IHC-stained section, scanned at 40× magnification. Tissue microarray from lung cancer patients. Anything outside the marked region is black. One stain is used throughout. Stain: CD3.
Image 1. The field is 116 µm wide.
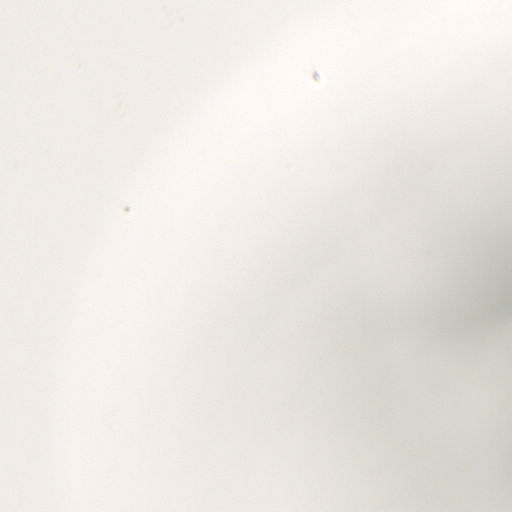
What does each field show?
Background.
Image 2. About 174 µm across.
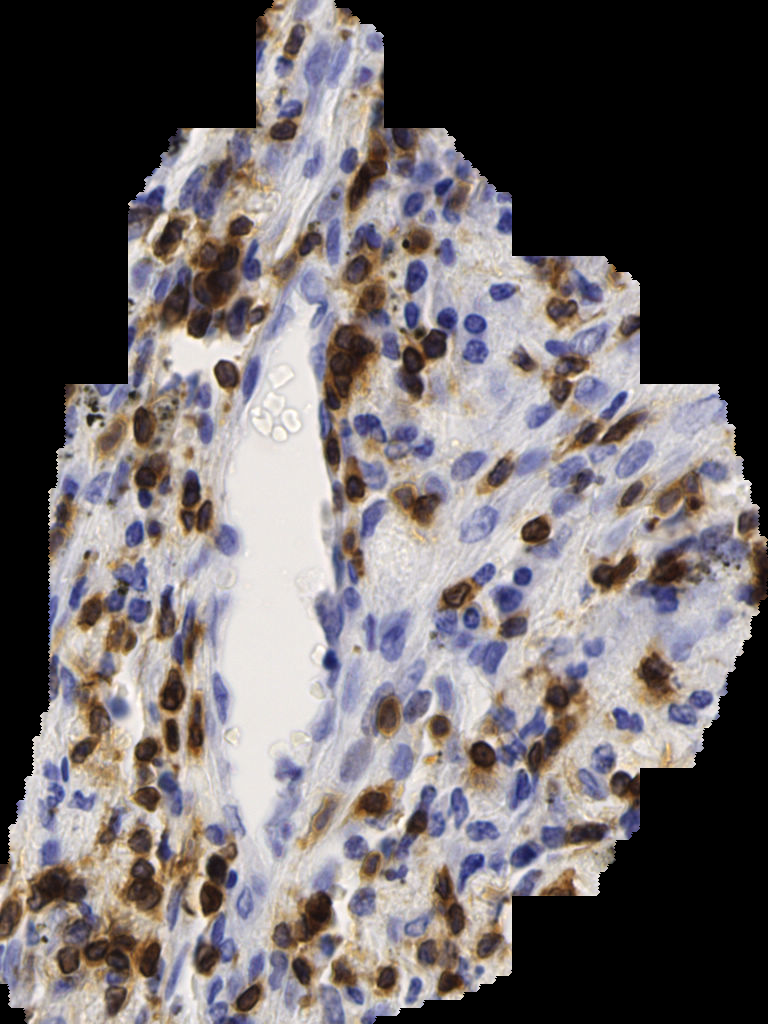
Immune cells.
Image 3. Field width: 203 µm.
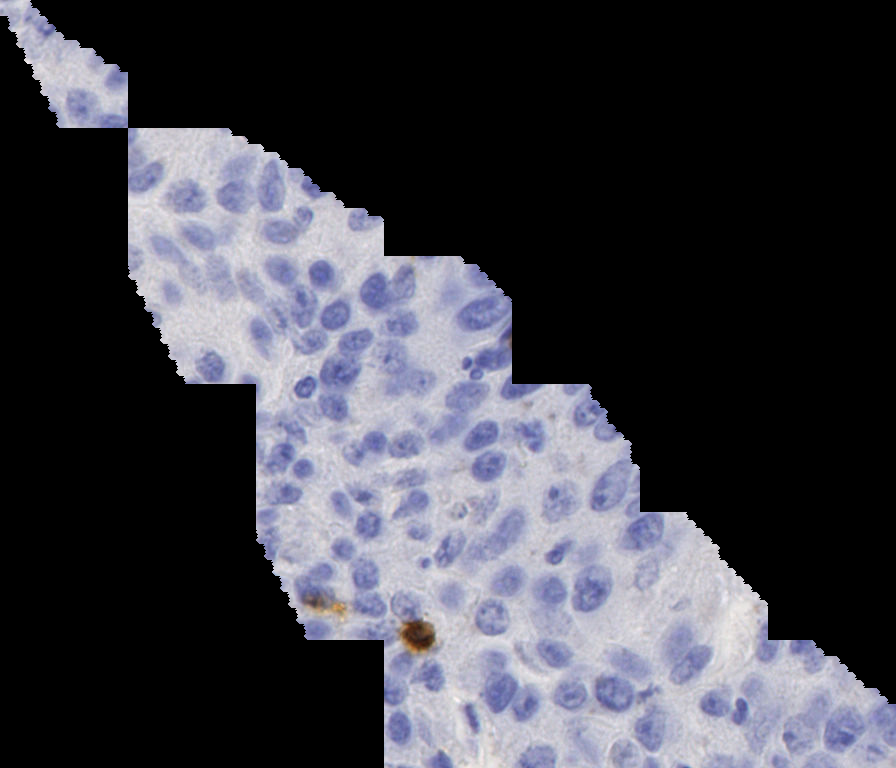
Tumor cells.
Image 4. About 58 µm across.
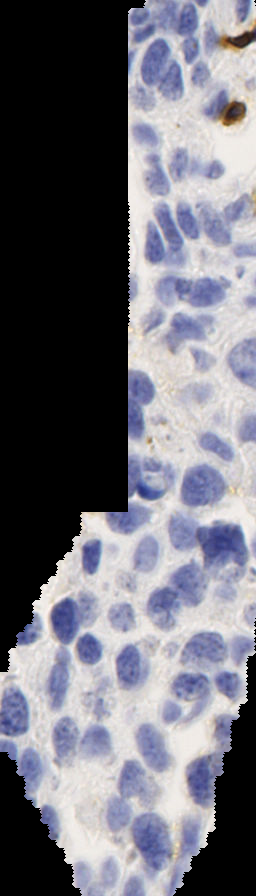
Tumor cells.